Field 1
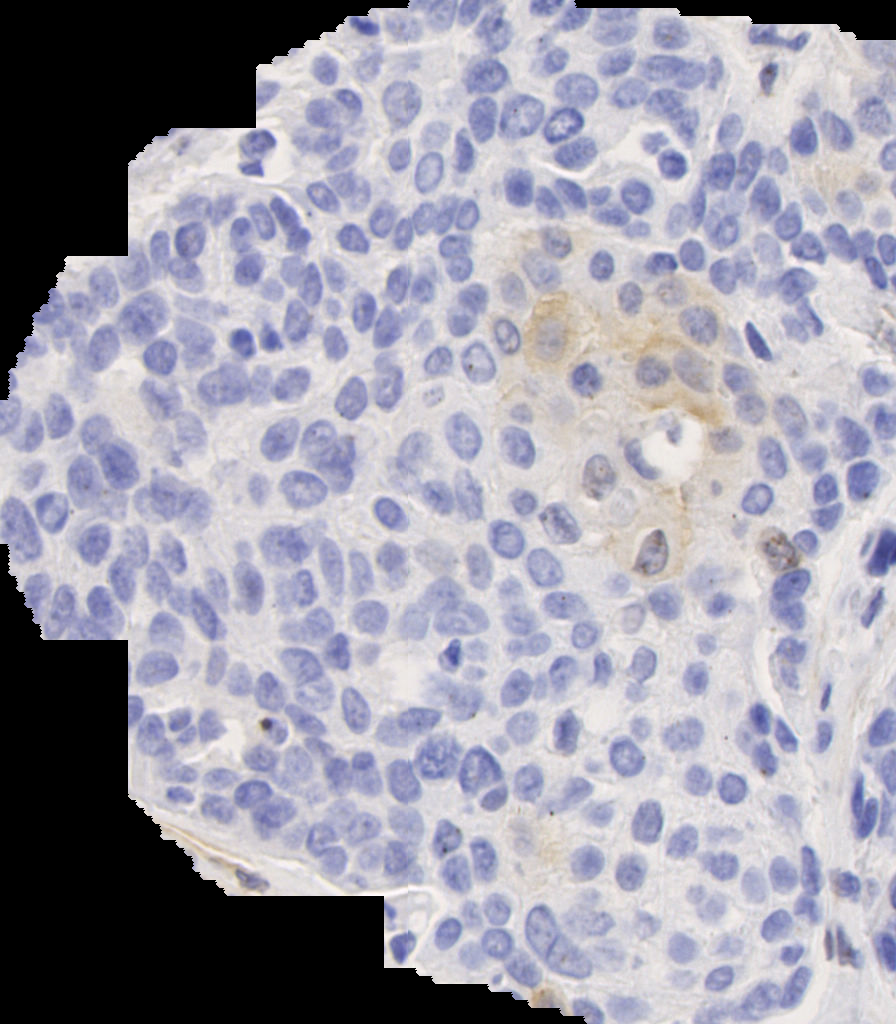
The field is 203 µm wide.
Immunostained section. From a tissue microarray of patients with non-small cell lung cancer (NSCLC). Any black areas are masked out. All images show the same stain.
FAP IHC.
Tumor.
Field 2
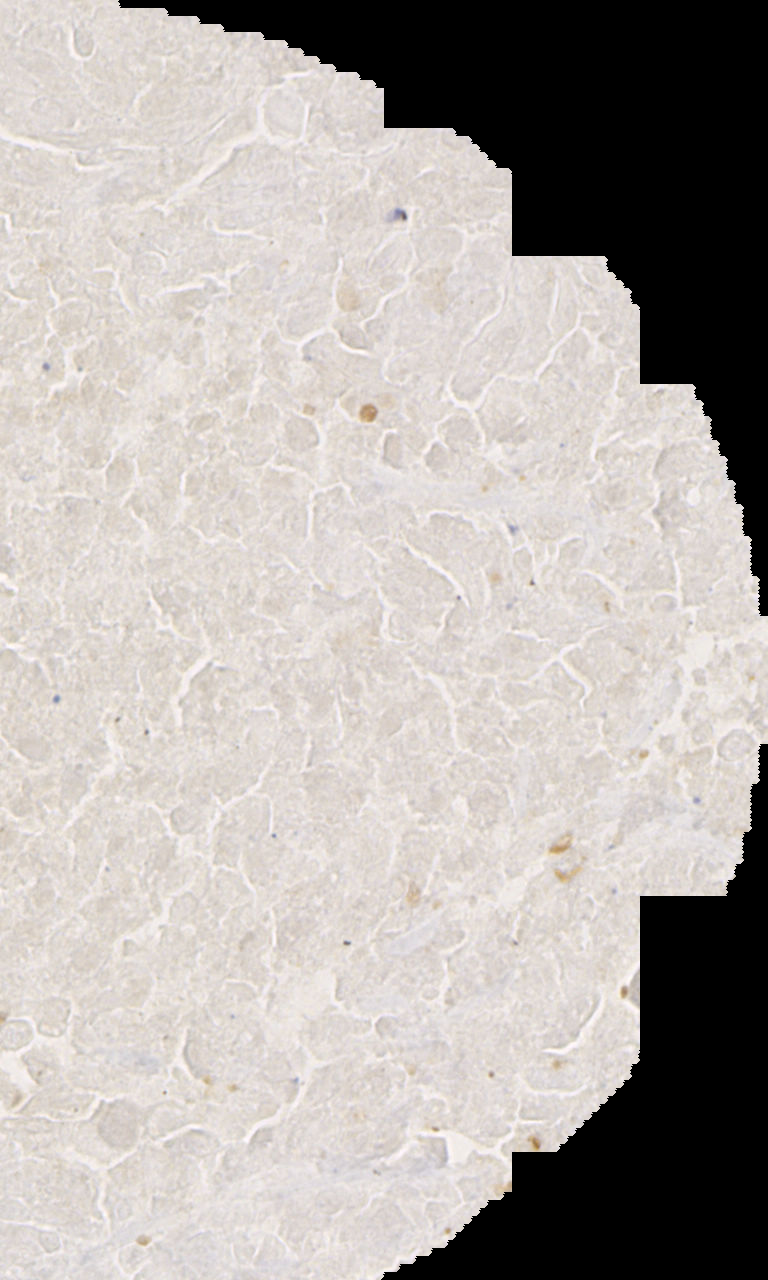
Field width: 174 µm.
Necrosis.
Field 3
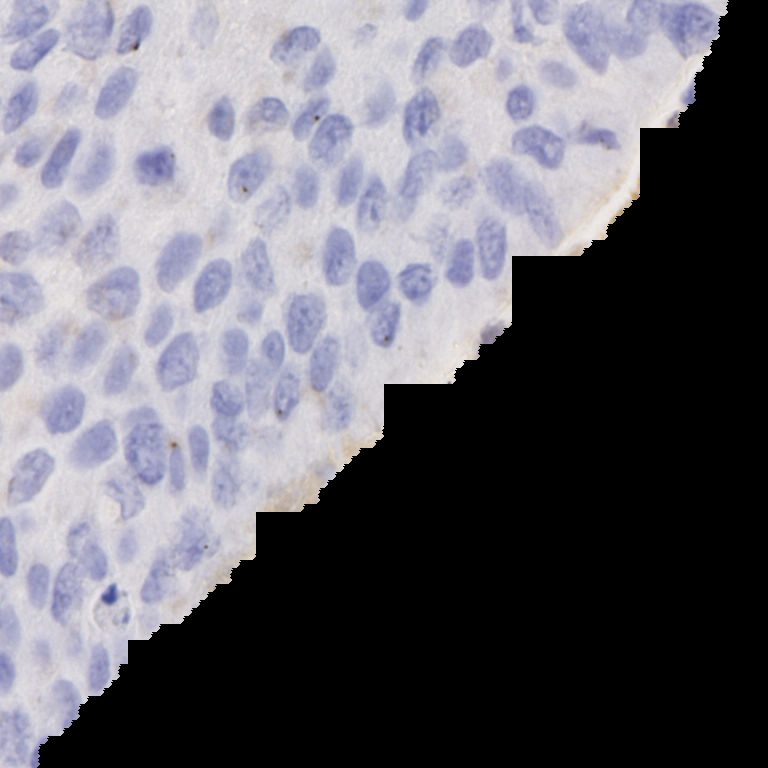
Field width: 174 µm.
Predominantly tumor.